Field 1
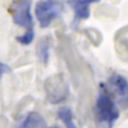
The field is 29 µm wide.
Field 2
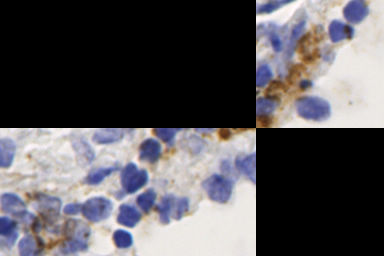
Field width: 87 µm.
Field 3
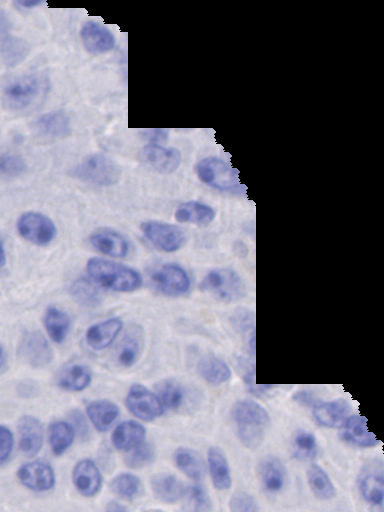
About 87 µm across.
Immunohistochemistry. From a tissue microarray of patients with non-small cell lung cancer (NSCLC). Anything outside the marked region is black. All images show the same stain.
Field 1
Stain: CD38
Tissue: alveoli
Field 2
Tissue: alveoli
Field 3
Tissue: tumor